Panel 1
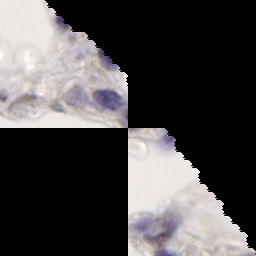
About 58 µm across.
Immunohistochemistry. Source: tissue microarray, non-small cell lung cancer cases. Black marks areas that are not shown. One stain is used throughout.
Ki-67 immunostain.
{"tissue": "alveoli"}
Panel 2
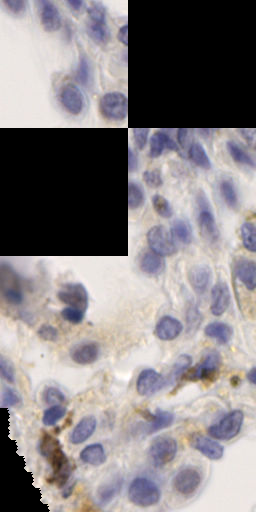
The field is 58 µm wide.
{"tissue": "alveoli"}